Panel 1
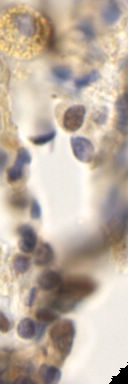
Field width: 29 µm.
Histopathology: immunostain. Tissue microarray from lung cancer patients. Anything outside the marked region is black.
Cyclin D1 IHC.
This field shows alveolar tissue.
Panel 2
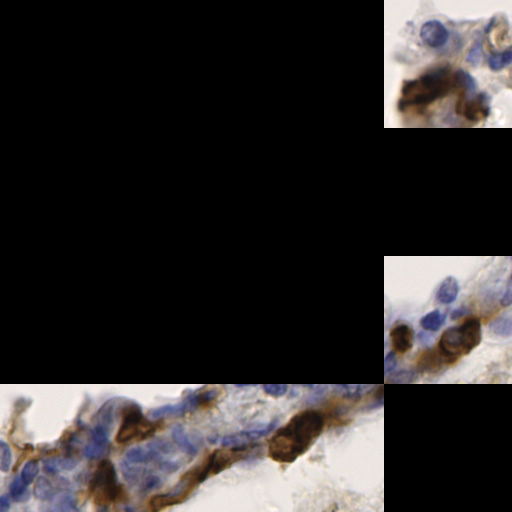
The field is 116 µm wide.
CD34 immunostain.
The region was marked as alveolar tissue.